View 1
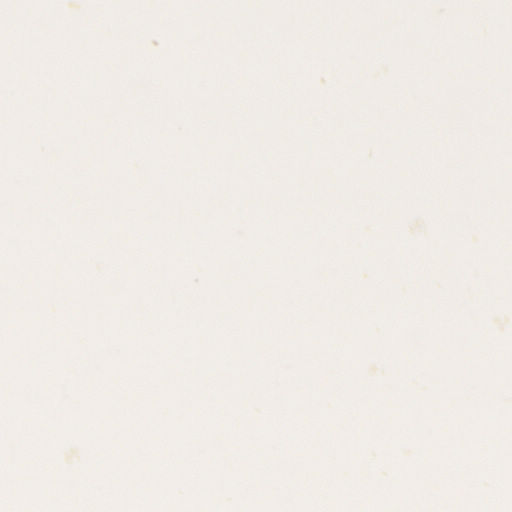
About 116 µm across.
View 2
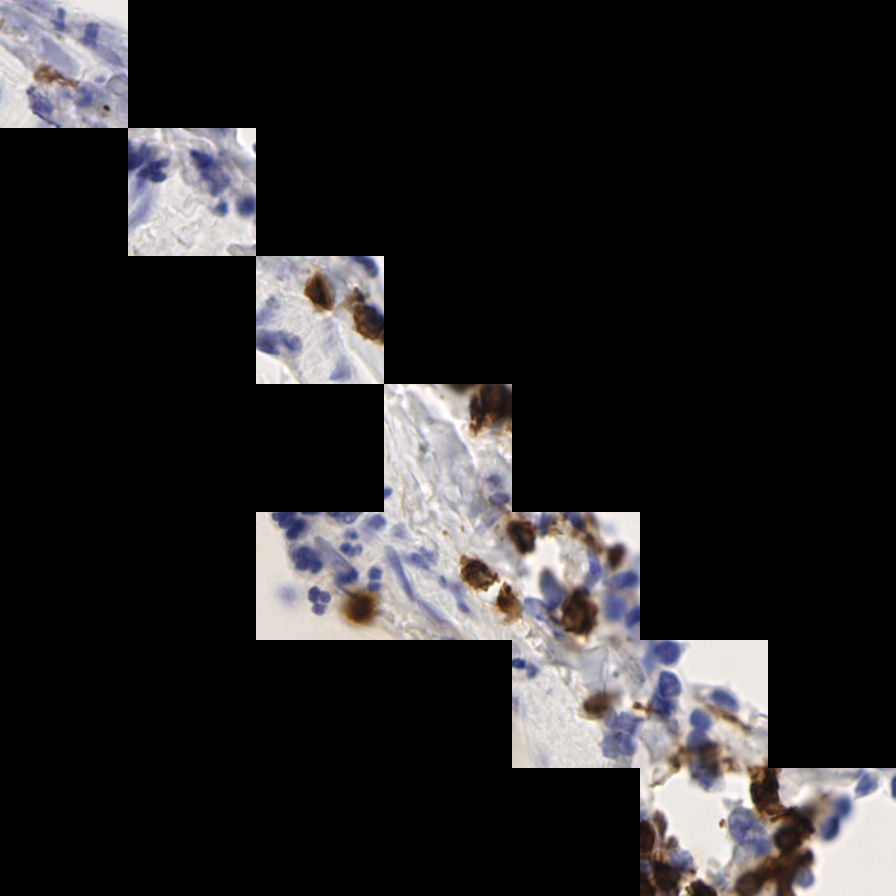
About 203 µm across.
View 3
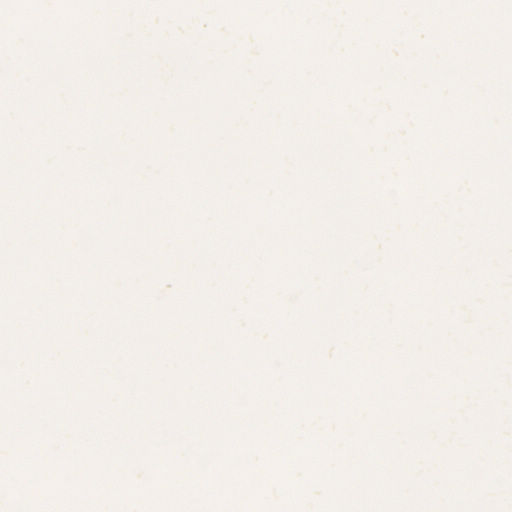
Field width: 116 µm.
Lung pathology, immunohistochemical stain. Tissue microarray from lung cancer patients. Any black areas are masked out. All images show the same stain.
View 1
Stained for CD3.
Background.
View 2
This field shows alveoli.
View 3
Labeled "background".